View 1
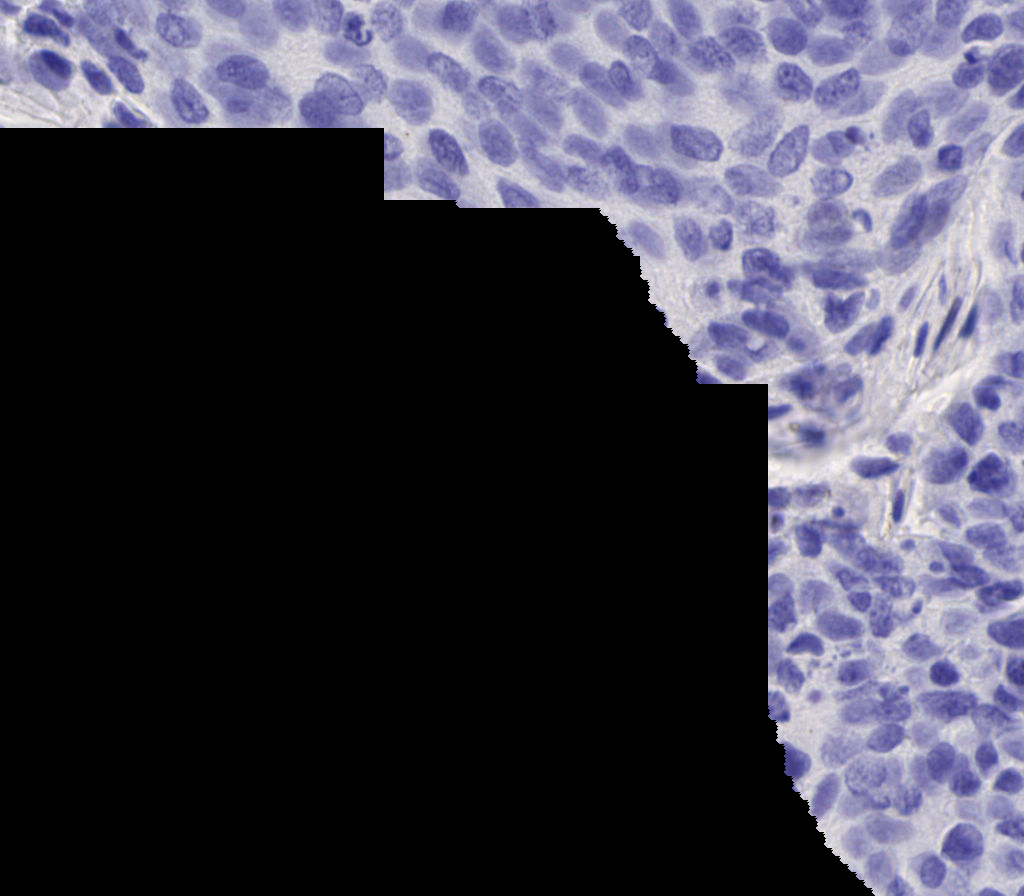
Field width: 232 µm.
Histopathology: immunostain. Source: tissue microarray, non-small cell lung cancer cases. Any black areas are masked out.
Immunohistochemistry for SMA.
{"tissue": "tumor"}
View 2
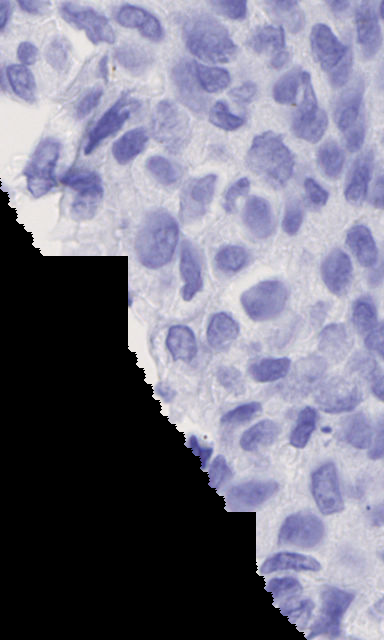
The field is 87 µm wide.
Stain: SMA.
{"tissue": "tumor"}